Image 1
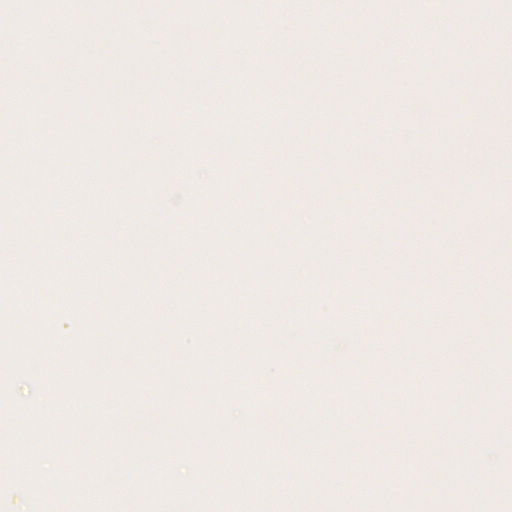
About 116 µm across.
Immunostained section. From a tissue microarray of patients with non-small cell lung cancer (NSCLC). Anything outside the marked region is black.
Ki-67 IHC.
Tissue type: background.
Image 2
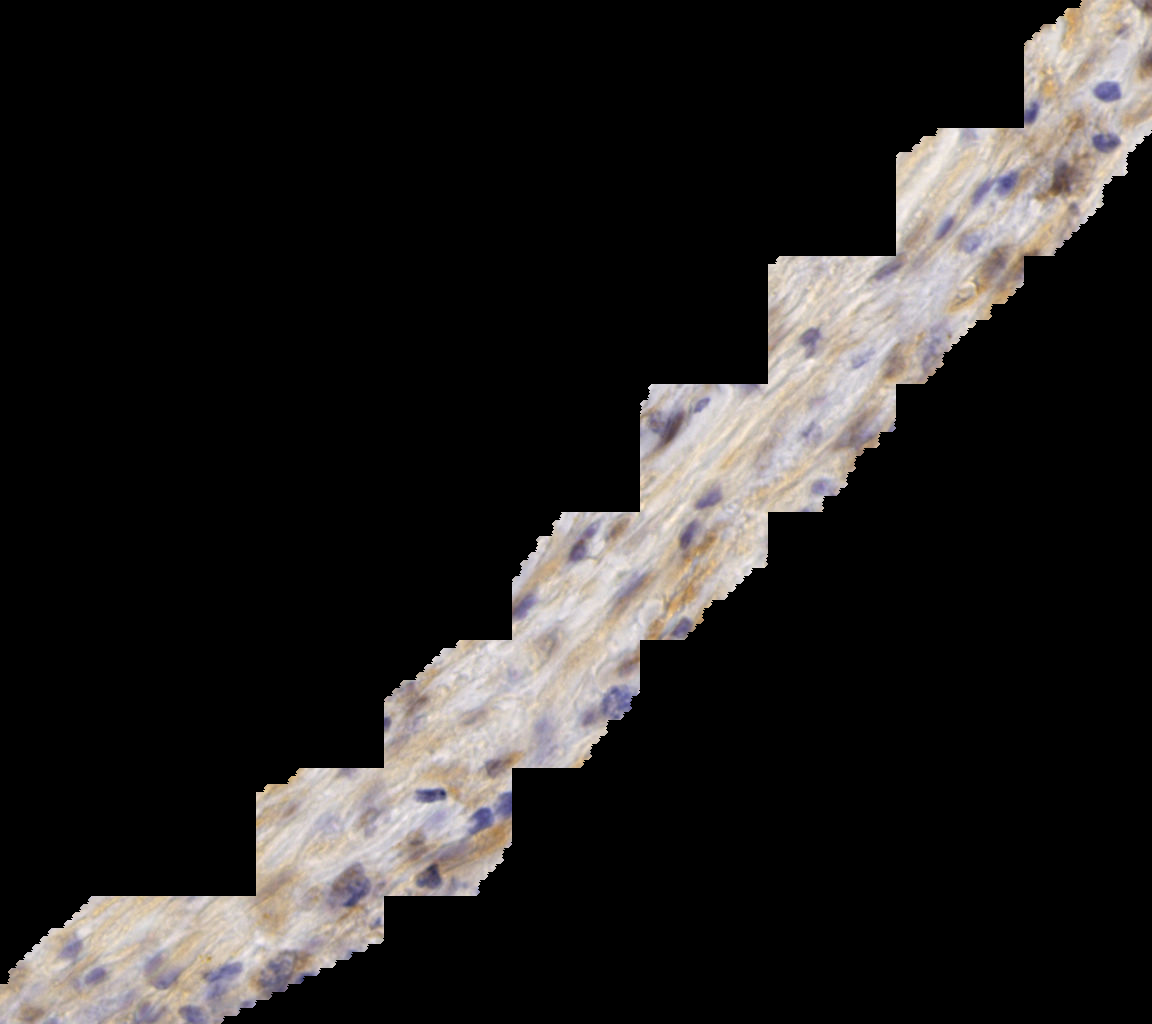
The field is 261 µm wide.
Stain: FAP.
The region was marked as stromal tissue.
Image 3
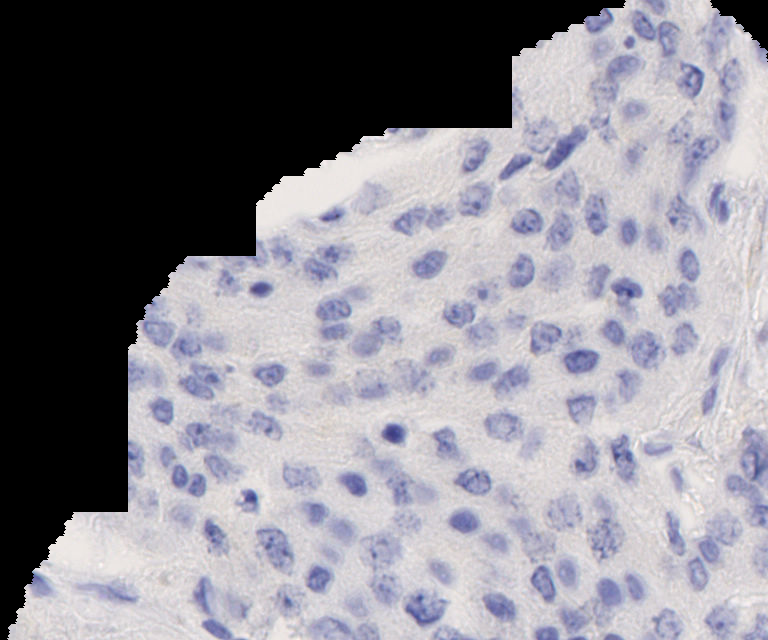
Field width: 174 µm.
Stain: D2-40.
The field consists mainly of tumor cells.